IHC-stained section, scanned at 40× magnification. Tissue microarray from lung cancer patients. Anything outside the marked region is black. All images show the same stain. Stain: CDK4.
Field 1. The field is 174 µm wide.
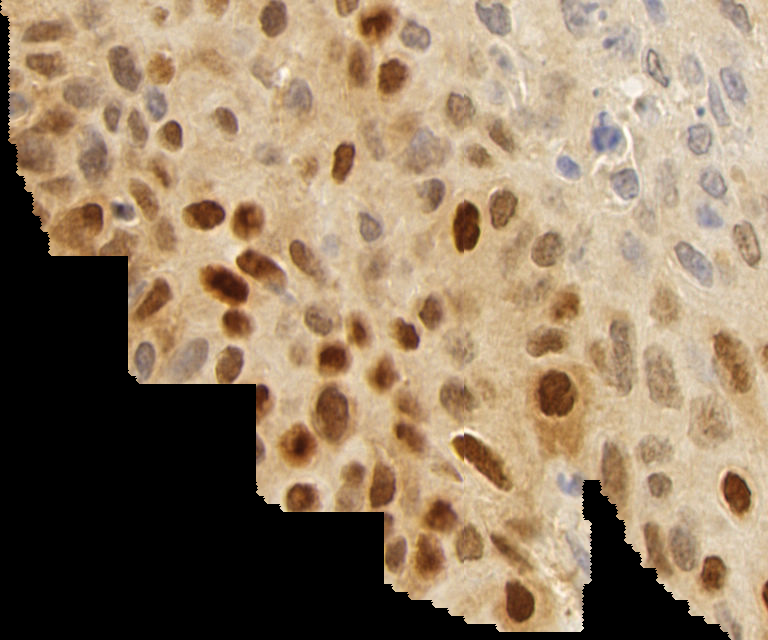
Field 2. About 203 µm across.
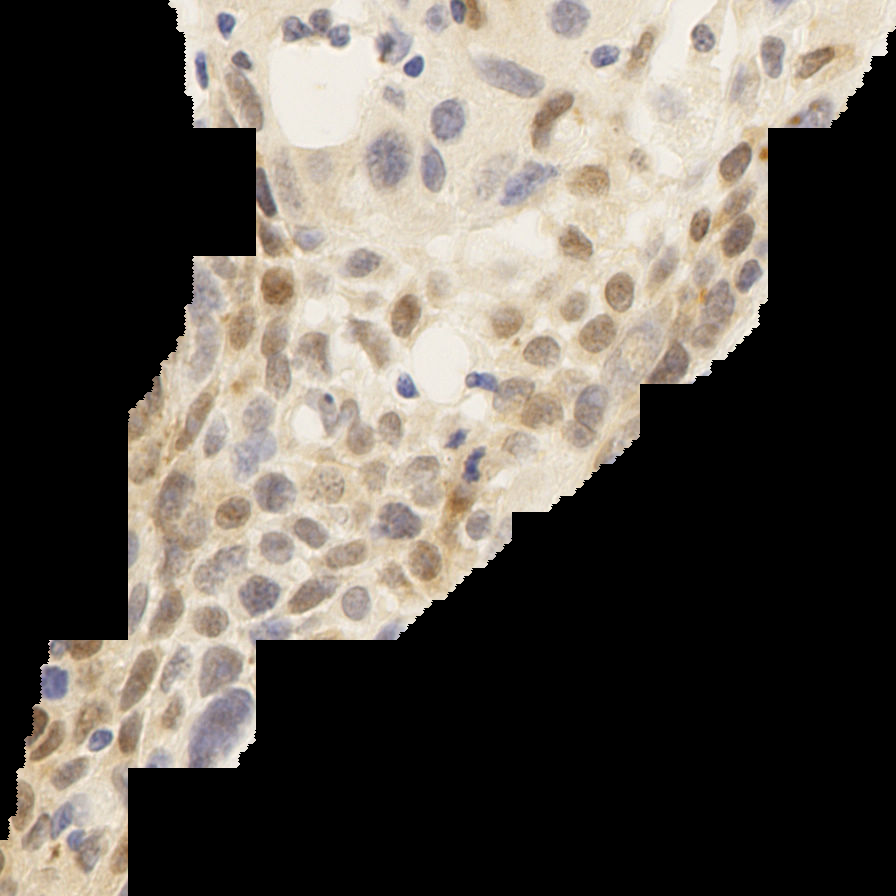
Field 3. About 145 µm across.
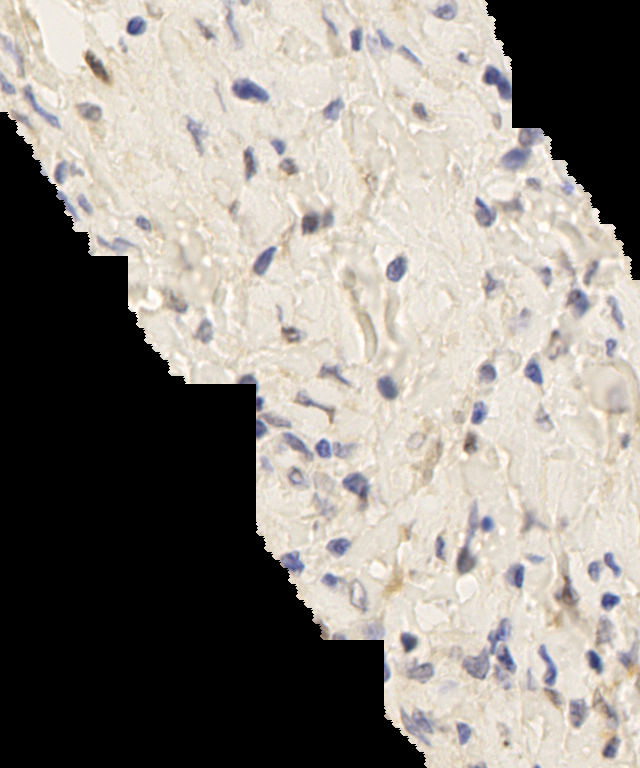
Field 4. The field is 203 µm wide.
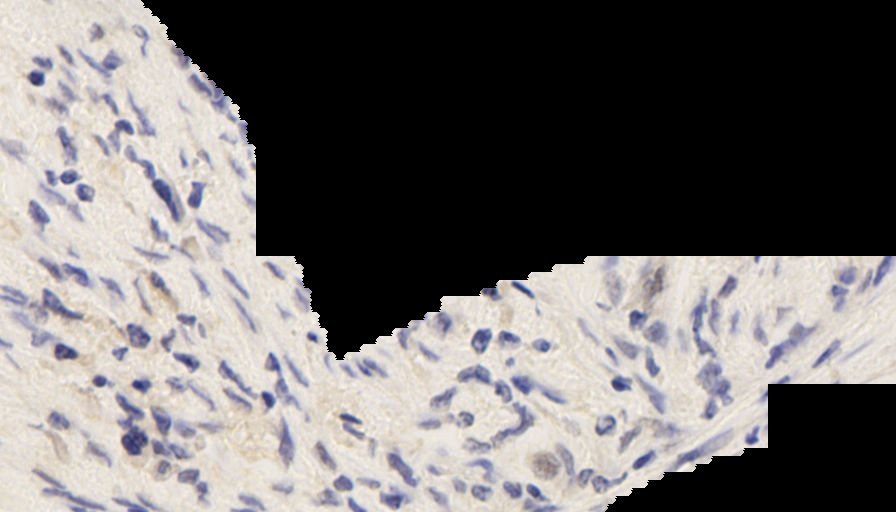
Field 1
This field shows tumor tissue.
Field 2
Tissue type: tumor tissue.
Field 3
Predominantly stroma.
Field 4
Stroma.